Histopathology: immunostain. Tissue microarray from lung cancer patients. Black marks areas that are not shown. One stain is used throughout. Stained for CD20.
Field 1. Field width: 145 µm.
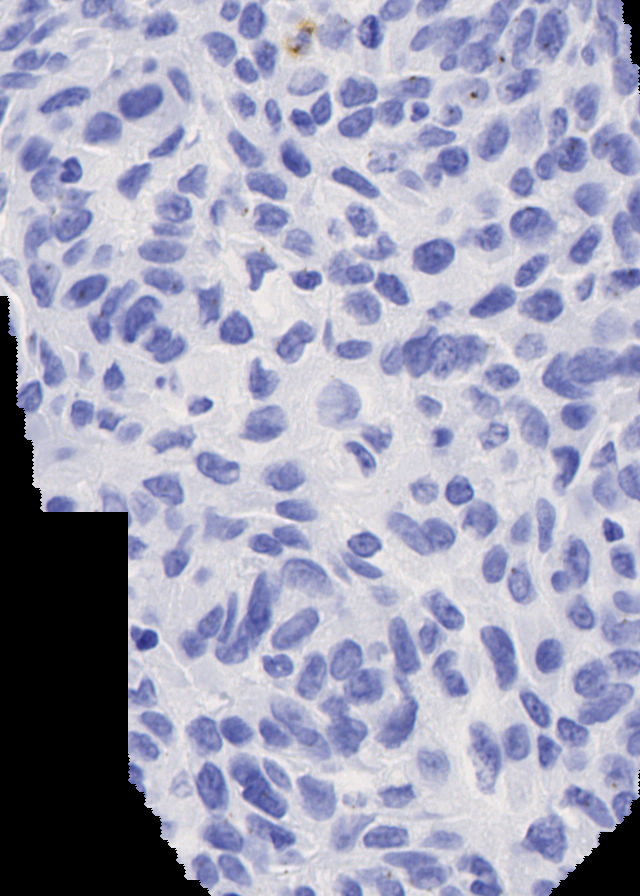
Tissue type: tumor tissue.
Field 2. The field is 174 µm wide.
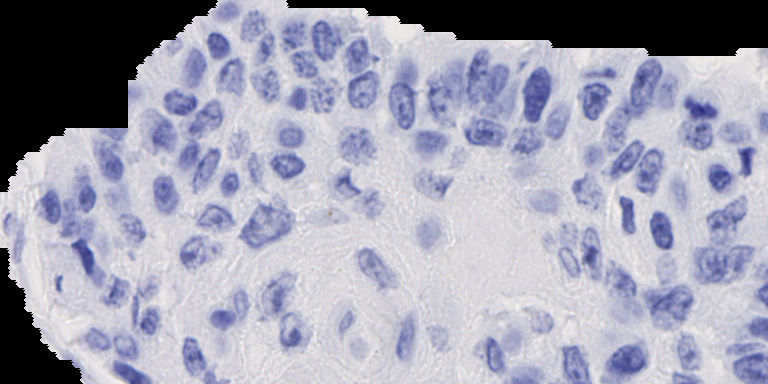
This field shows tumor tissue.
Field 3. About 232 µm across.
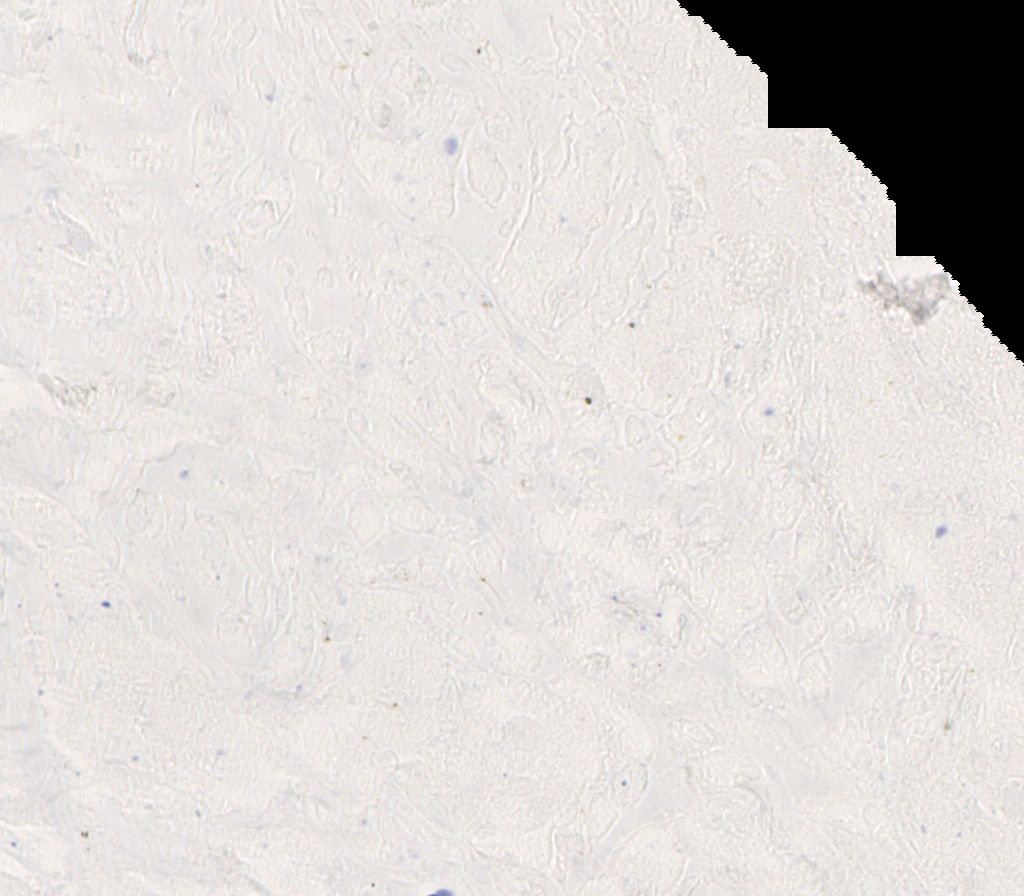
This field shows necrotic tissue.
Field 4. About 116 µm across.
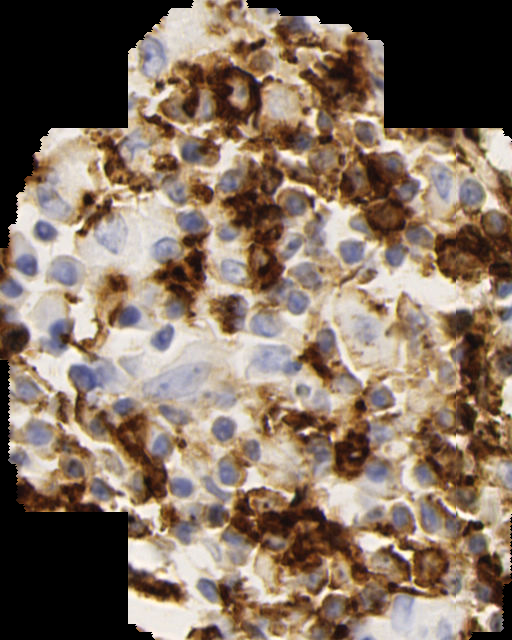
Immune cells.